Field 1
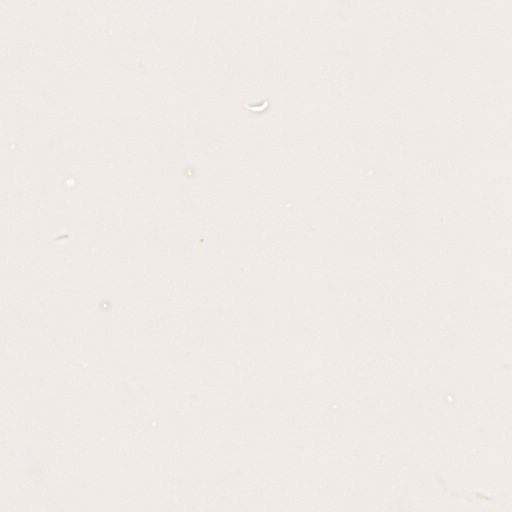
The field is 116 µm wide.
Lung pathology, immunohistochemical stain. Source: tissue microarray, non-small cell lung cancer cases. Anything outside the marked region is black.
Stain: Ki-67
Tissue: background
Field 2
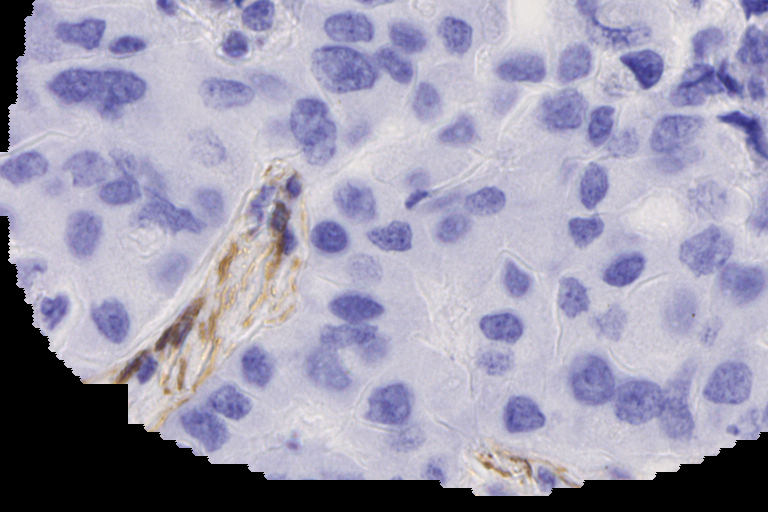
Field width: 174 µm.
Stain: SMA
Tissue: tumor